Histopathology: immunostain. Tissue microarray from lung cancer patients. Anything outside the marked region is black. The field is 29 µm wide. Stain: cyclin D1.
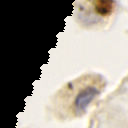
Alveoli.